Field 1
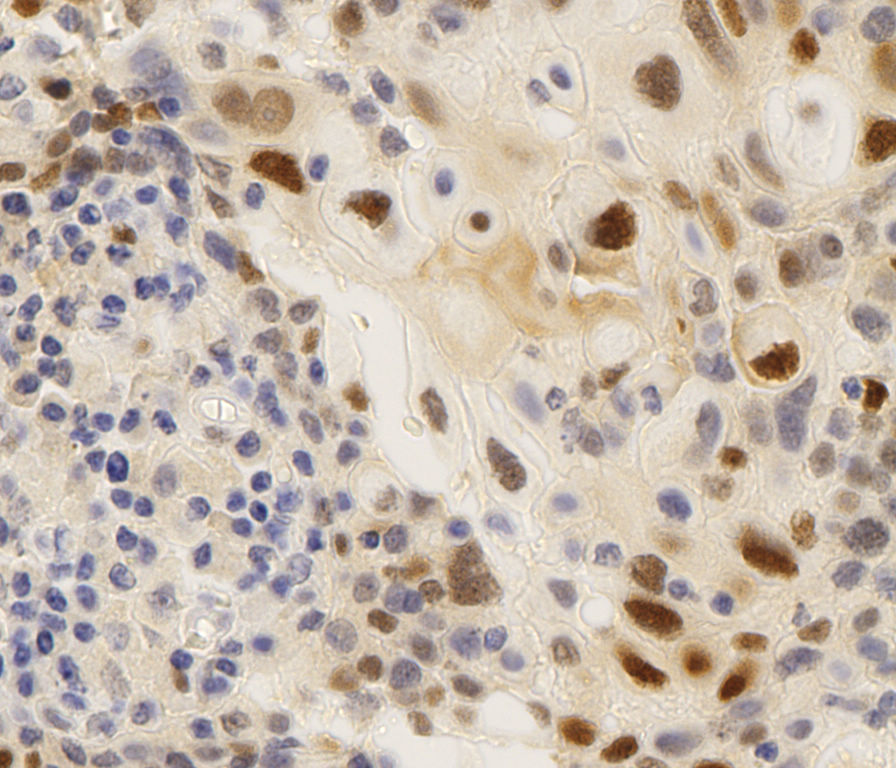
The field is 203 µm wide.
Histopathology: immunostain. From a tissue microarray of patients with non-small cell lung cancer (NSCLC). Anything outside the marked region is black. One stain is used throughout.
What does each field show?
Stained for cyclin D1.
Tumor tissue.
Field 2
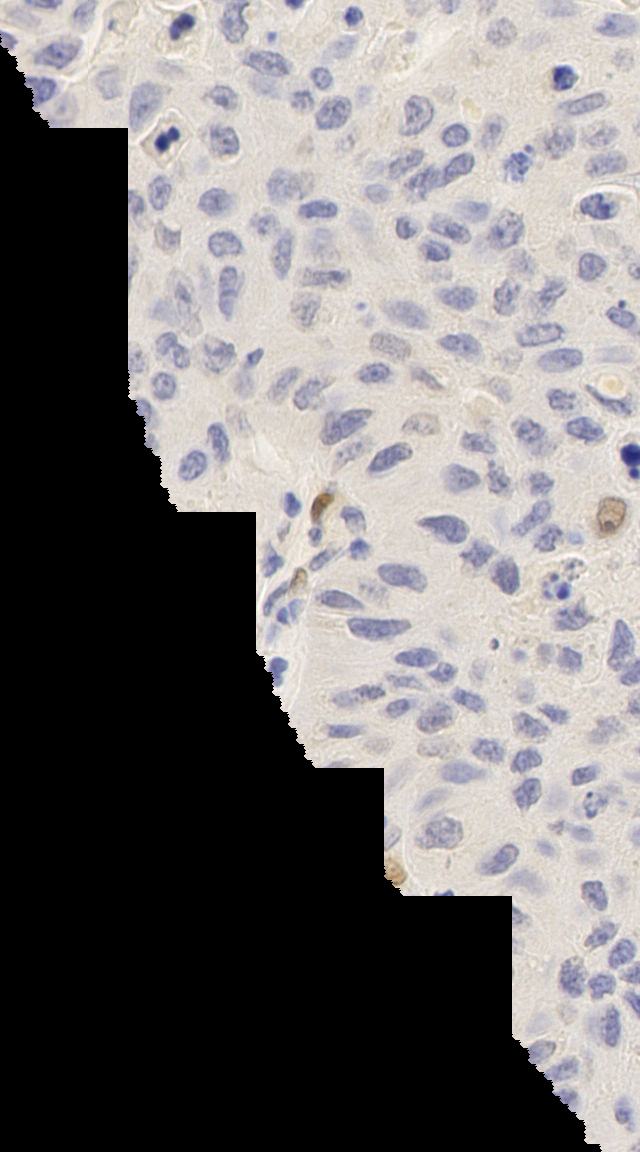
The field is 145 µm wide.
Tumor tissue.
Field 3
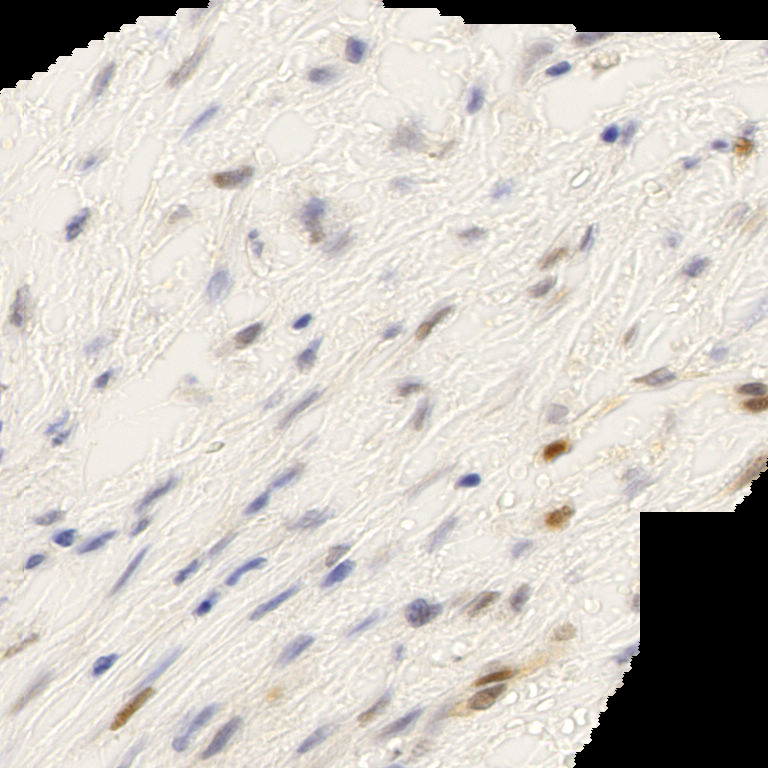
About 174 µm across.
Stroma.